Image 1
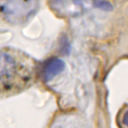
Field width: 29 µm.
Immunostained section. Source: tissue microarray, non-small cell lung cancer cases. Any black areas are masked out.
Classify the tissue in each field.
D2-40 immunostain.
Alveolar tissue.
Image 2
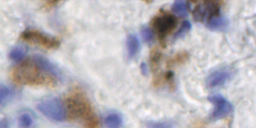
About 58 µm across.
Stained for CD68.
Alveolar tissue.
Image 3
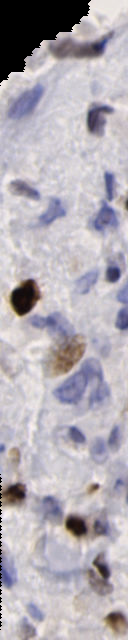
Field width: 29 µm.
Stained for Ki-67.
Stroma.
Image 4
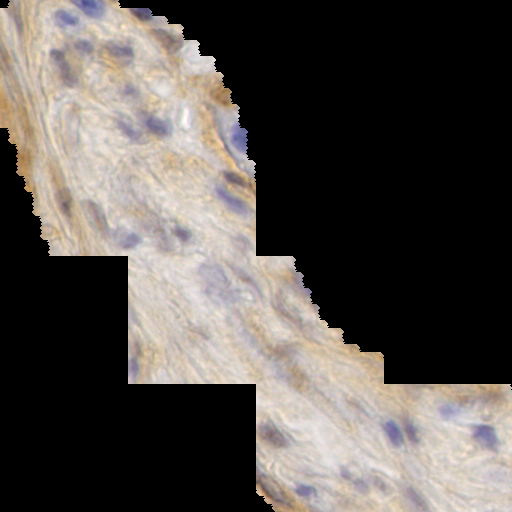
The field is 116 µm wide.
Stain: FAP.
Stroma.
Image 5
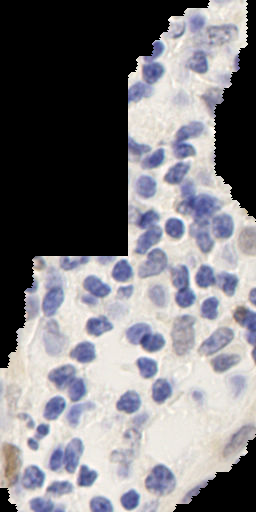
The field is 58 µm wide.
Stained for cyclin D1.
Immune cells.
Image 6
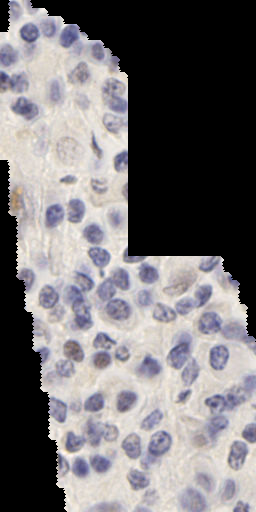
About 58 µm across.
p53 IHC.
Immune cells.